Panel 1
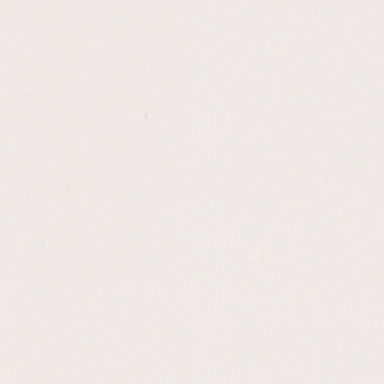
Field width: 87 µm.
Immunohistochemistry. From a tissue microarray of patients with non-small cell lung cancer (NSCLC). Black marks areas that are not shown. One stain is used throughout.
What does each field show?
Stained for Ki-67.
Background.
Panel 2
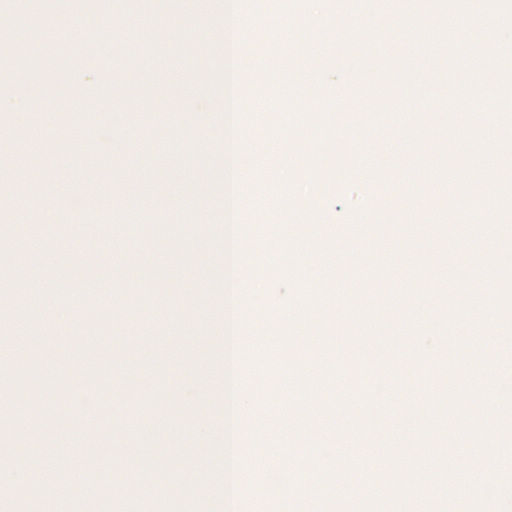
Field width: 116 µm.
Background.
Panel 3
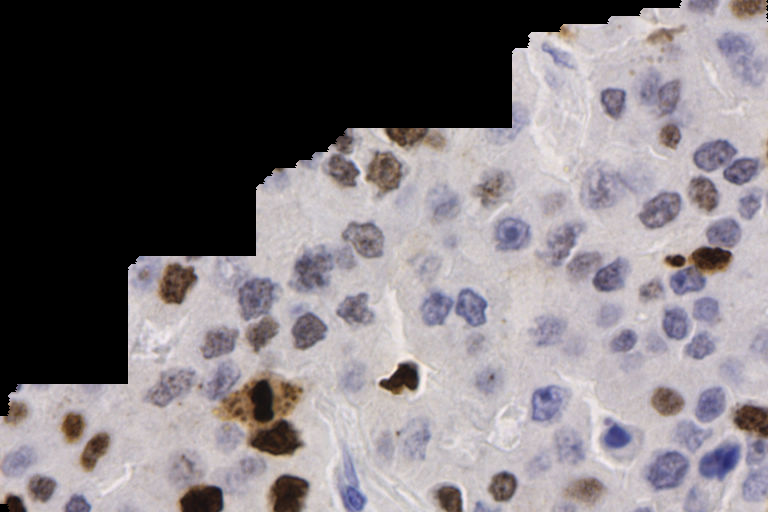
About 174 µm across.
Tumor.
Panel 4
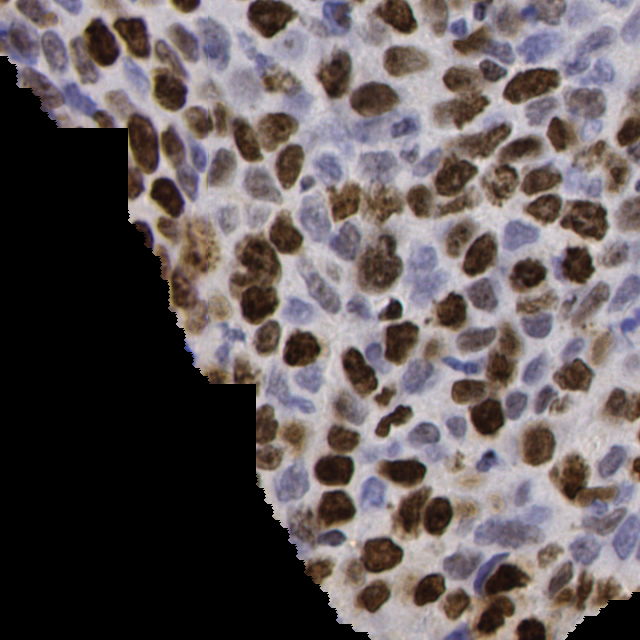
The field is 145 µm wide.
Tumor.
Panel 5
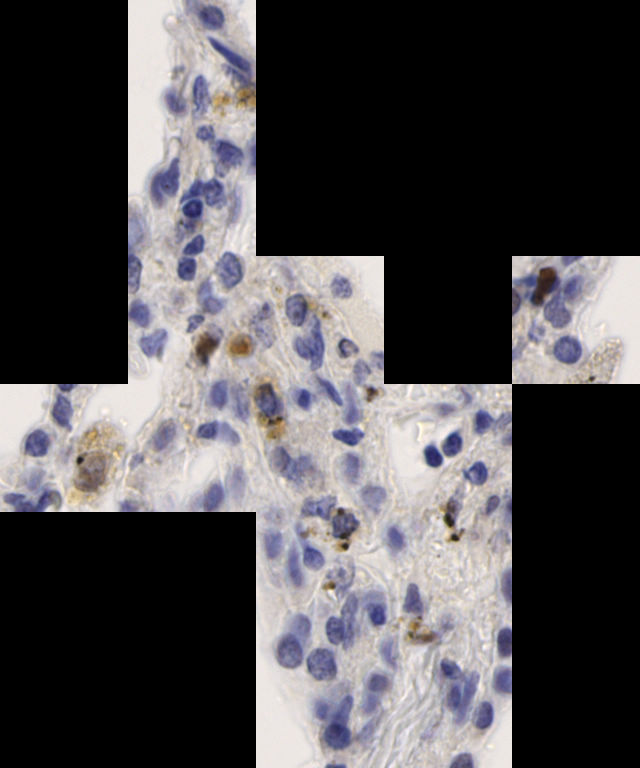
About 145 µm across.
Alveolar tissue.
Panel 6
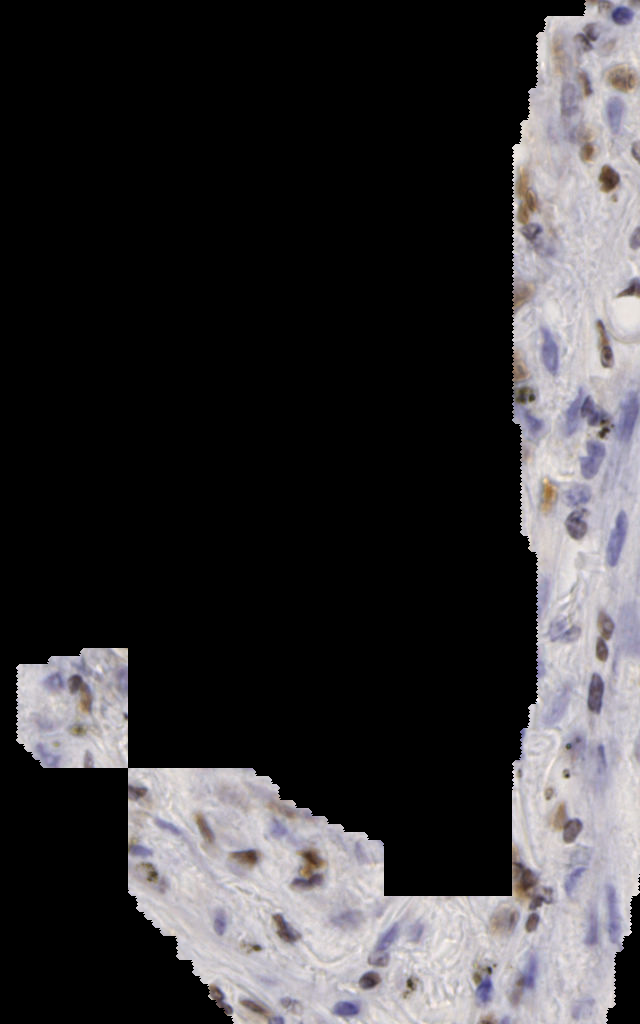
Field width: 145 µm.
Stromal tissue.